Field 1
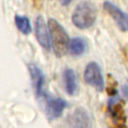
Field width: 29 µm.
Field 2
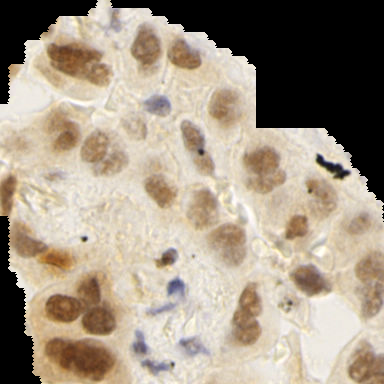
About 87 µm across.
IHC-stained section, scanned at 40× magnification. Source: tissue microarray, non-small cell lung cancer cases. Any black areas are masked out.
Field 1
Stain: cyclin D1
Tissue: alveoli
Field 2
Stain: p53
Tissue: tumor